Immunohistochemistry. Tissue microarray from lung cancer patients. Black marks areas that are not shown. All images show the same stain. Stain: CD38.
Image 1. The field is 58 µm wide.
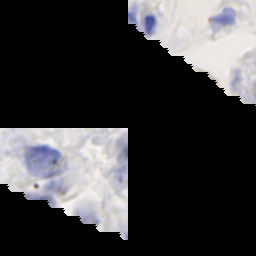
{"tissue": "alveoli"}
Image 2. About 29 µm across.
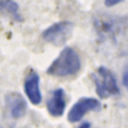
{"tissue": "alveoli"}